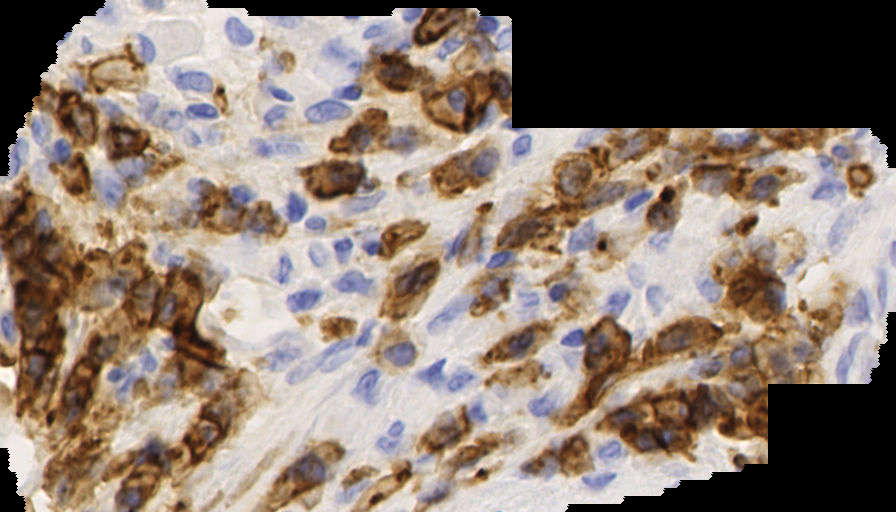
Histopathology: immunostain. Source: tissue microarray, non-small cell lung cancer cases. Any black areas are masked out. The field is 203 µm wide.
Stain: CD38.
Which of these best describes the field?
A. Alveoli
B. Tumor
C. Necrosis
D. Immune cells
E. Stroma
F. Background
D. Immune cells